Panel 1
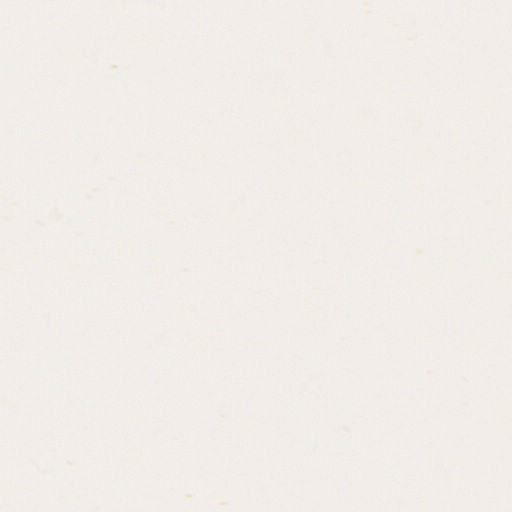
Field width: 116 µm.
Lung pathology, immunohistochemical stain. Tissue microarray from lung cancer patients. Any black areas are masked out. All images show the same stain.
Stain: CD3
Tissue: background
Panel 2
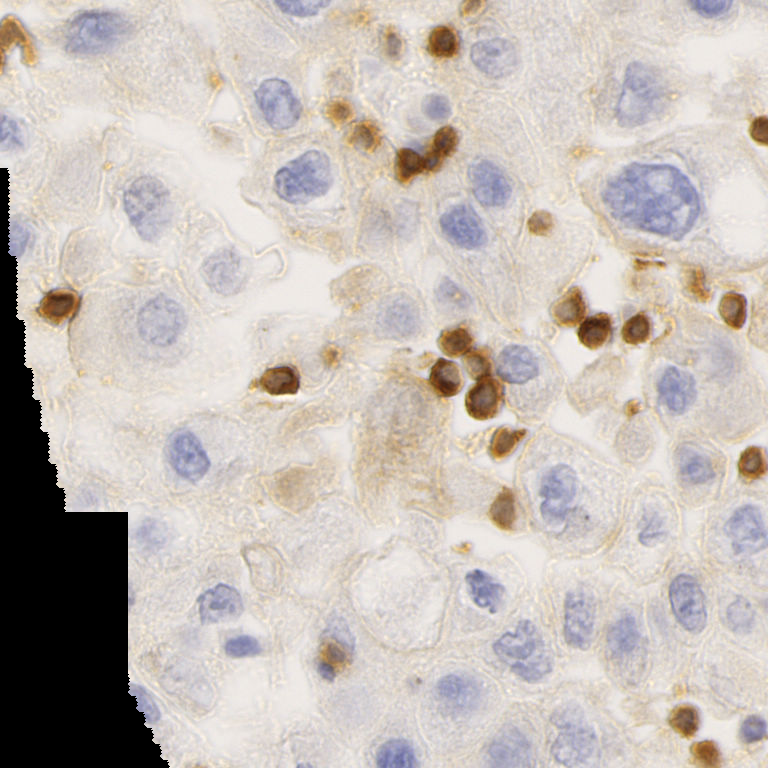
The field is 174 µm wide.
Tissue: tumor
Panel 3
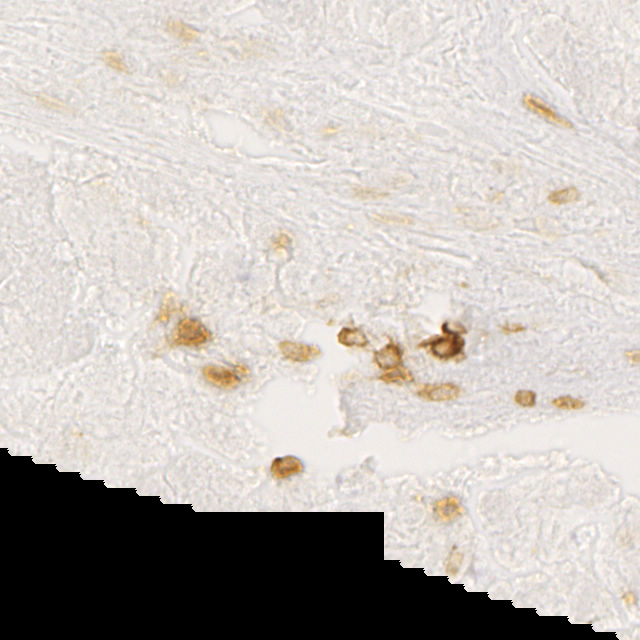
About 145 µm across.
Tissue: necrosis